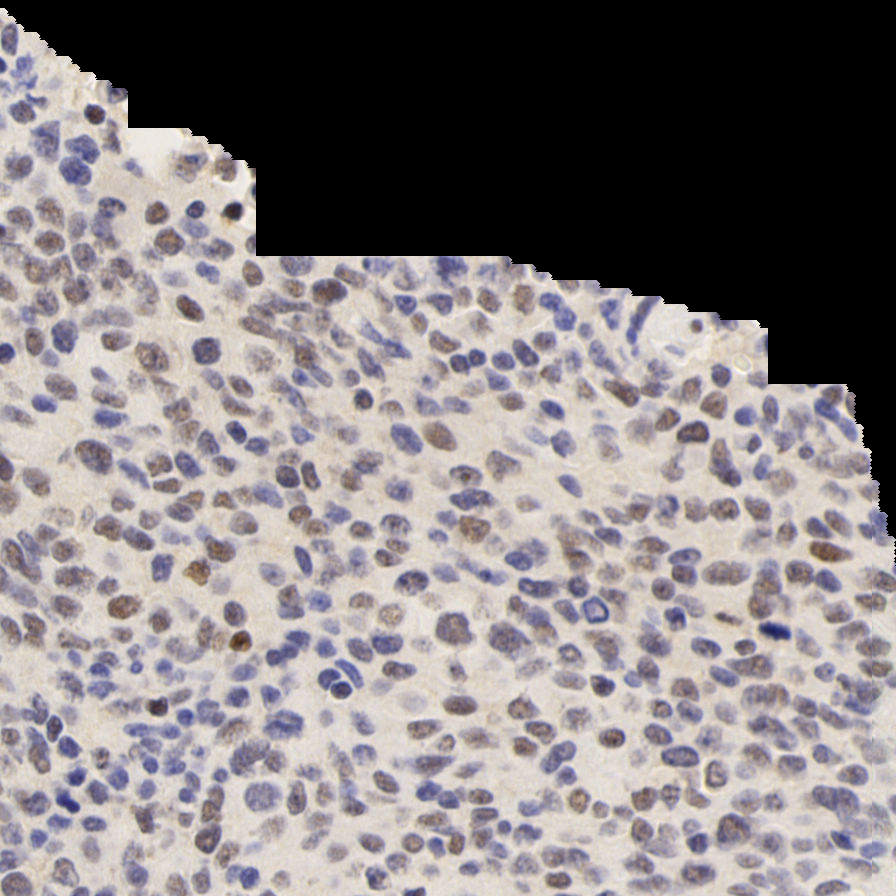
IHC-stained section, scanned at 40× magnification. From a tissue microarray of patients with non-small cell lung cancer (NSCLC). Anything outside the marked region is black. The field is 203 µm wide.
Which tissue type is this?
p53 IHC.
Tumor tissue.